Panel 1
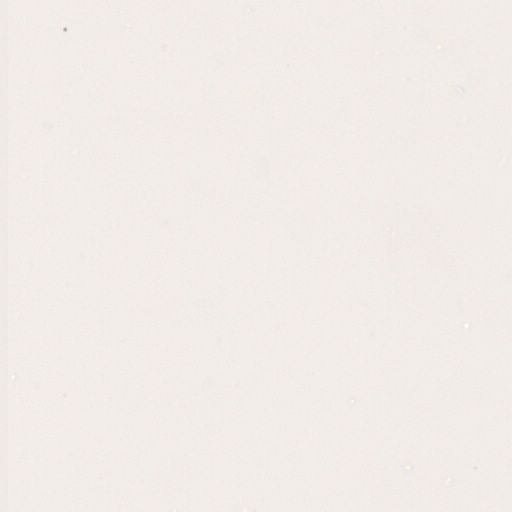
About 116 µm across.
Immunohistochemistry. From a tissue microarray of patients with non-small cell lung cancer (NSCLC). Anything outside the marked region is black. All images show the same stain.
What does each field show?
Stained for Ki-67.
Background.
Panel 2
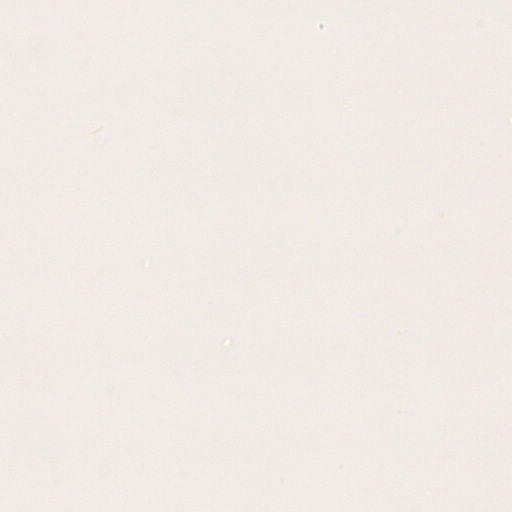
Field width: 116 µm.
Background.
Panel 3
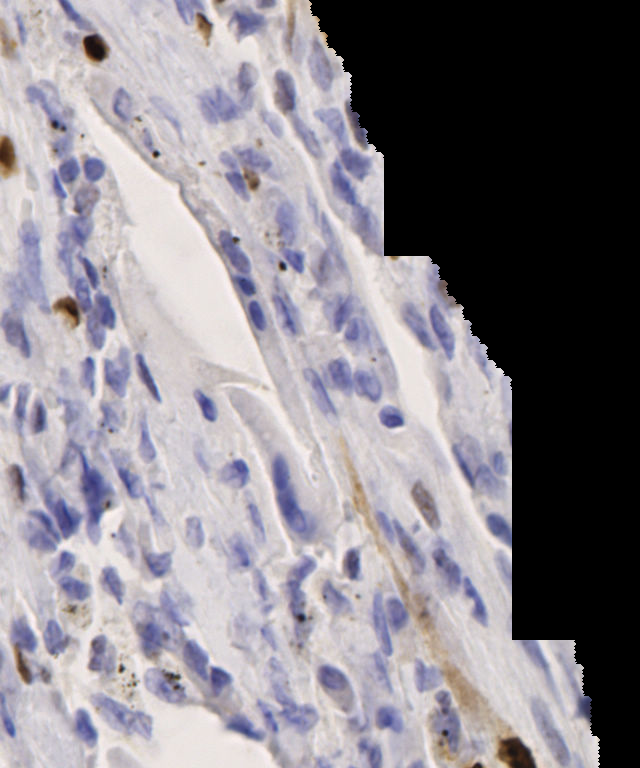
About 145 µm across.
Stroma.
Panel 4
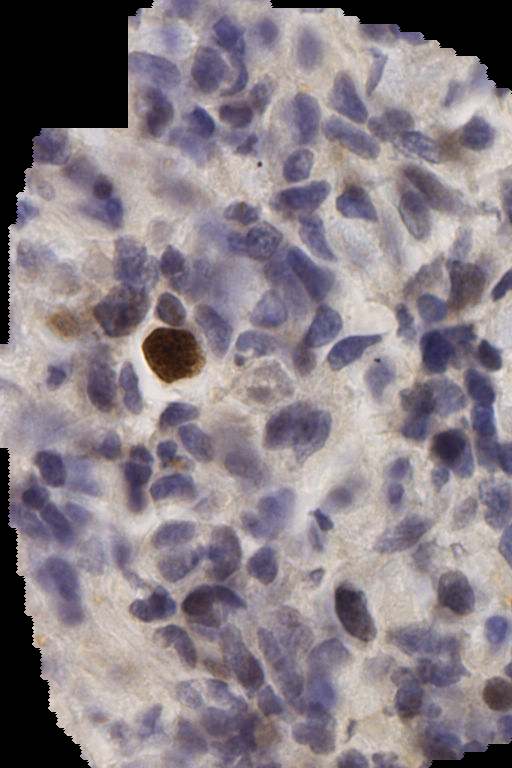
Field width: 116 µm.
Tumor.